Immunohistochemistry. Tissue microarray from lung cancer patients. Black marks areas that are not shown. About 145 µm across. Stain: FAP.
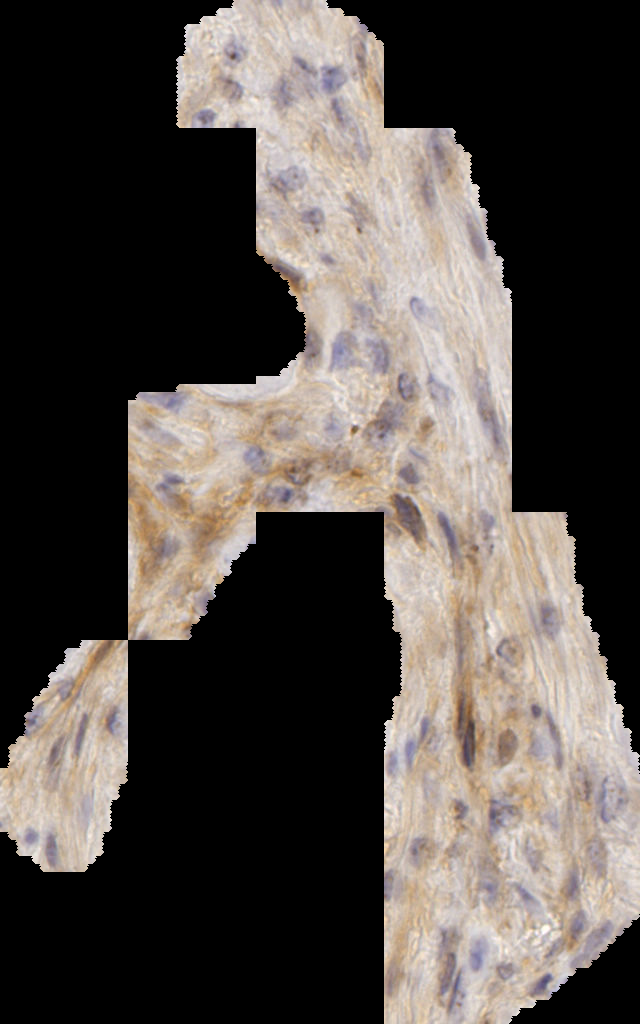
Tissue: stroma